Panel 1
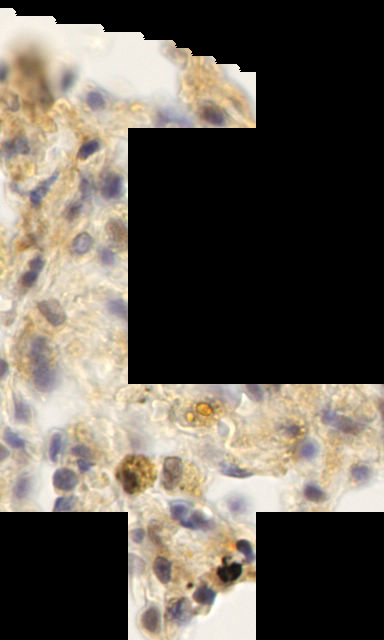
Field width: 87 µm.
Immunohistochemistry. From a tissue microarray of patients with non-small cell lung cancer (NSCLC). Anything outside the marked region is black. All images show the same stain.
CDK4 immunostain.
{"tissue": "alveoli"}
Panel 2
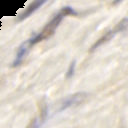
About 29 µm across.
{"tissue": "stroma"}
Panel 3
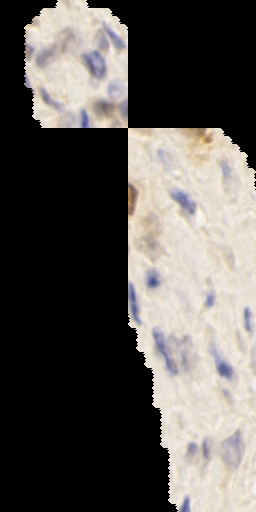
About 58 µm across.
{"tissue": "stroma"}